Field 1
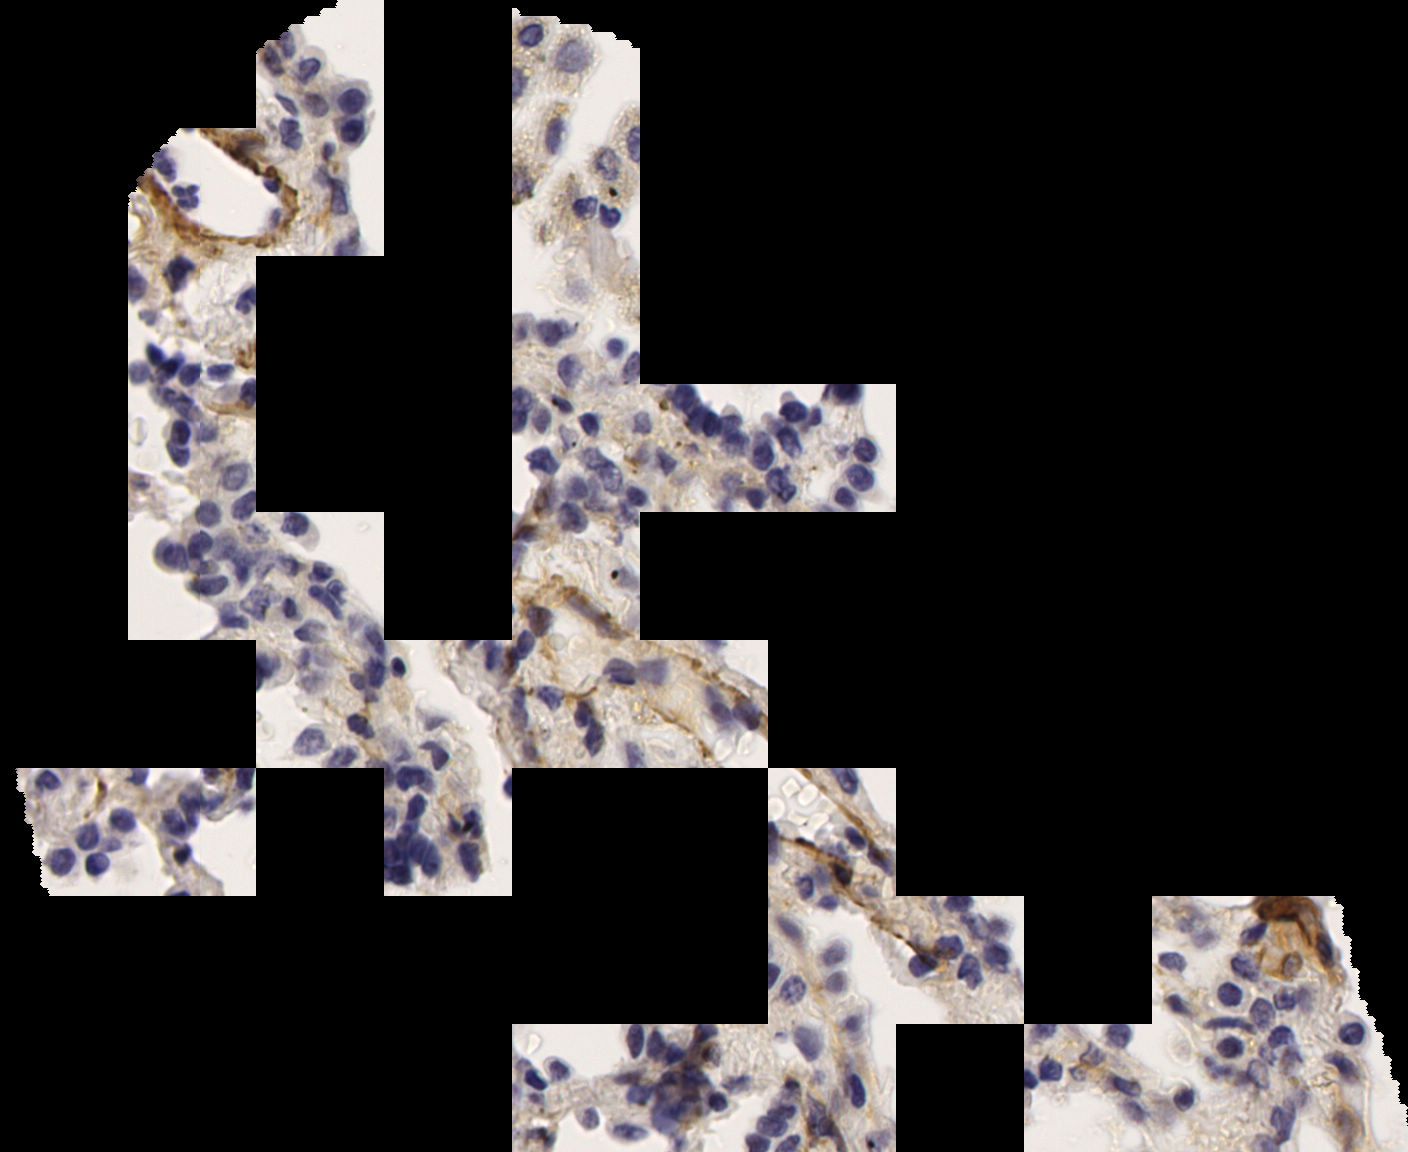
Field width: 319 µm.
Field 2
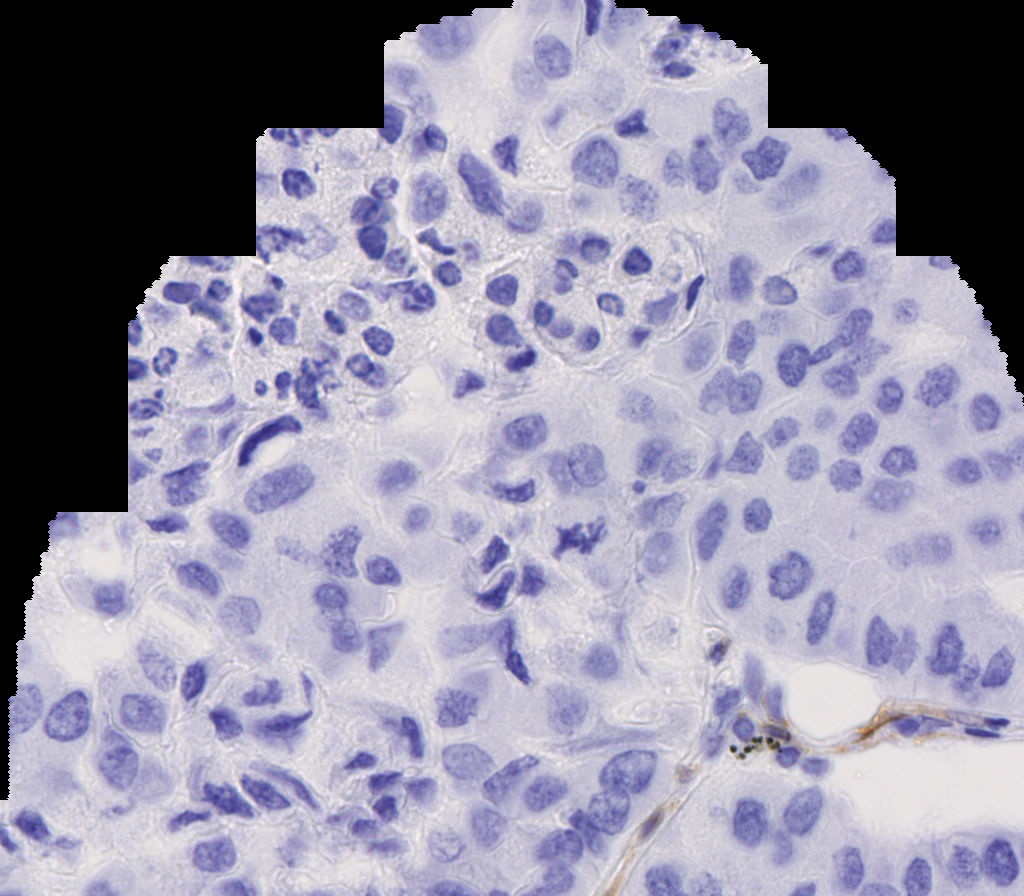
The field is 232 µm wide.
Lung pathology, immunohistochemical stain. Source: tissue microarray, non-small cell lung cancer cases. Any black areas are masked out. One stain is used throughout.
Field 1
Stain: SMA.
Alveoli.
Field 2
Tumor.